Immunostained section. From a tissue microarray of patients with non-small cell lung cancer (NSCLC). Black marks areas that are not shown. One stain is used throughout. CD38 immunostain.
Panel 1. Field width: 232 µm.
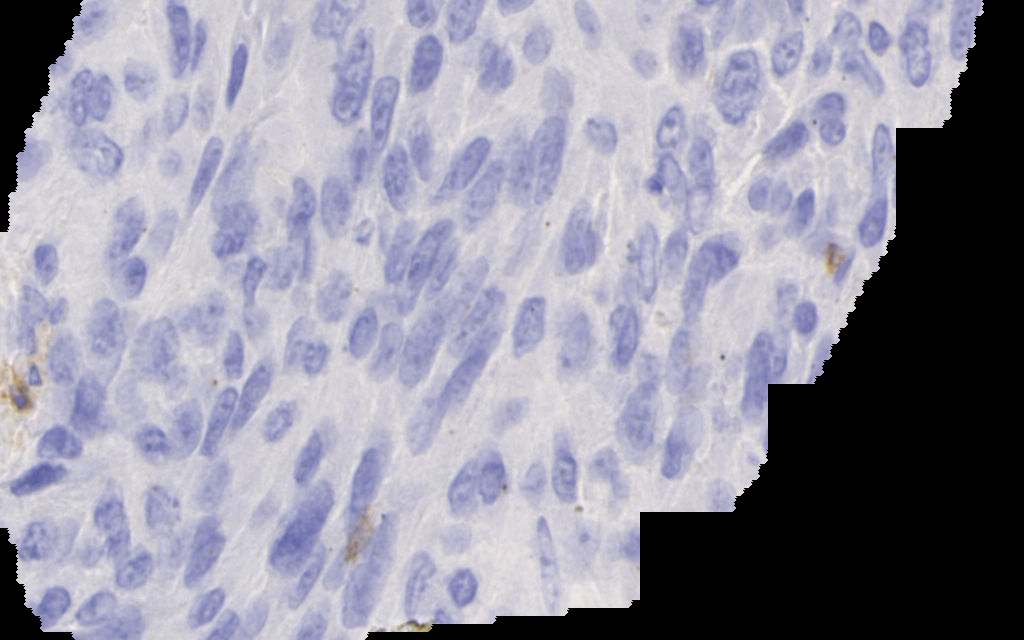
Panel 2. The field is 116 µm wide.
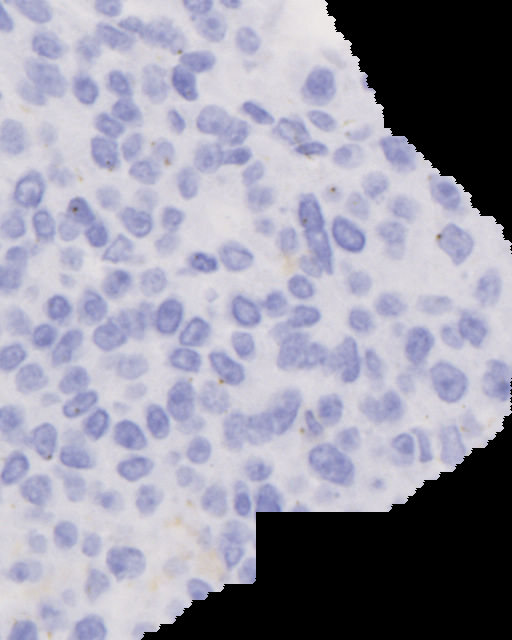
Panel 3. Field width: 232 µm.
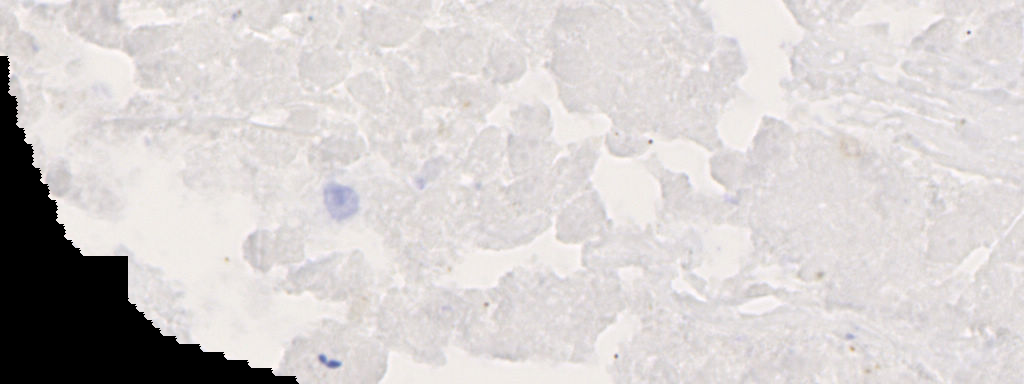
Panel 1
The region was marked as tumor.
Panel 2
Predominantly tumor.
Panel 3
Predominantly necrotic tissue.